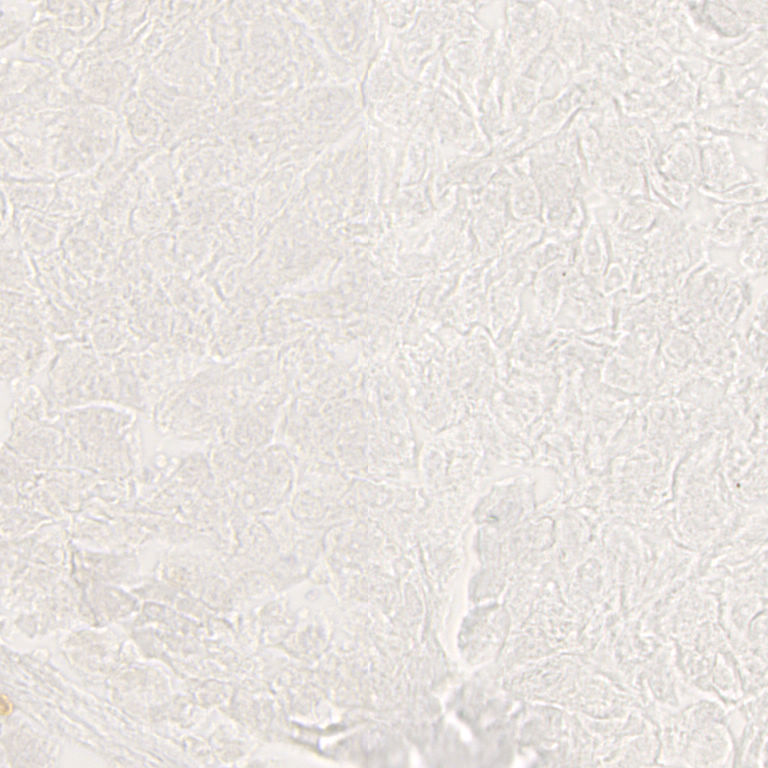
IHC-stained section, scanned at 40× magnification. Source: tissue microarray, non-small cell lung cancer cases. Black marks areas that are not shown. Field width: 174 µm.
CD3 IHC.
The region was marked as necrosis.